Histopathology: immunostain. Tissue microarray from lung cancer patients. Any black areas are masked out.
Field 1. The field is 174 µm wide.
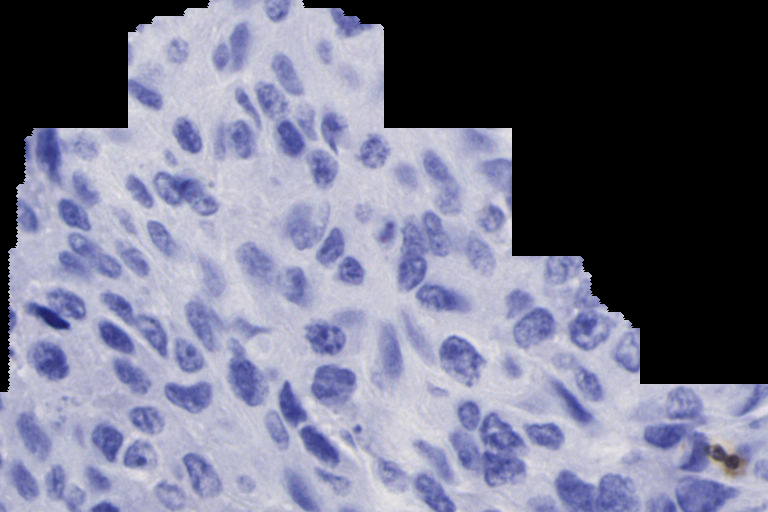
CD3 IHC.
{"tissue": "tumor"}
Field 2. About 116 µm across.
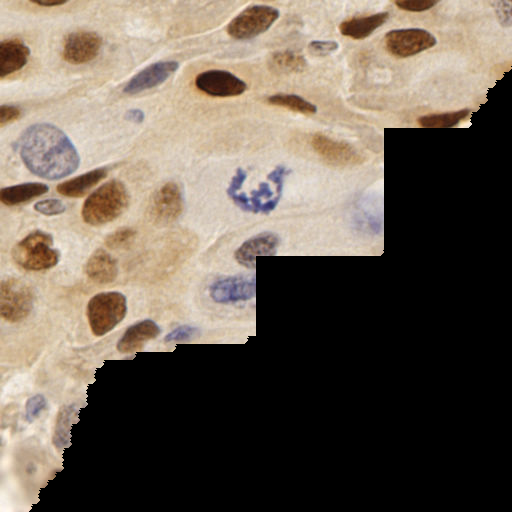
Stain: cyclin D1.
{"tissue": "tumor"}